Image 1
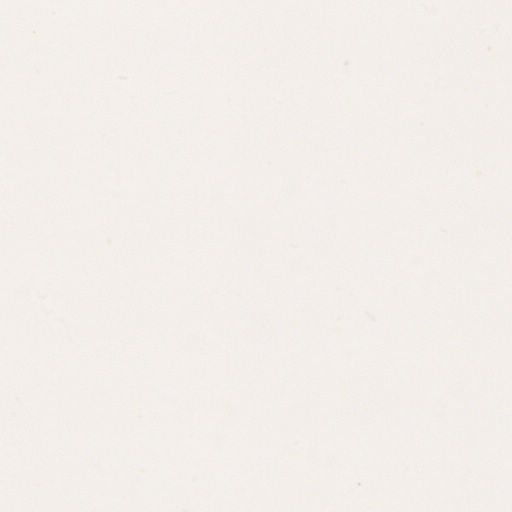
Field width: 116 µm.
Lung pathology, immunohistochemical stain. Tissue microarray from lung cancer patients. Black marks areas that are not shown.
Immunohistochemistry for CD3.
Labeled "background".
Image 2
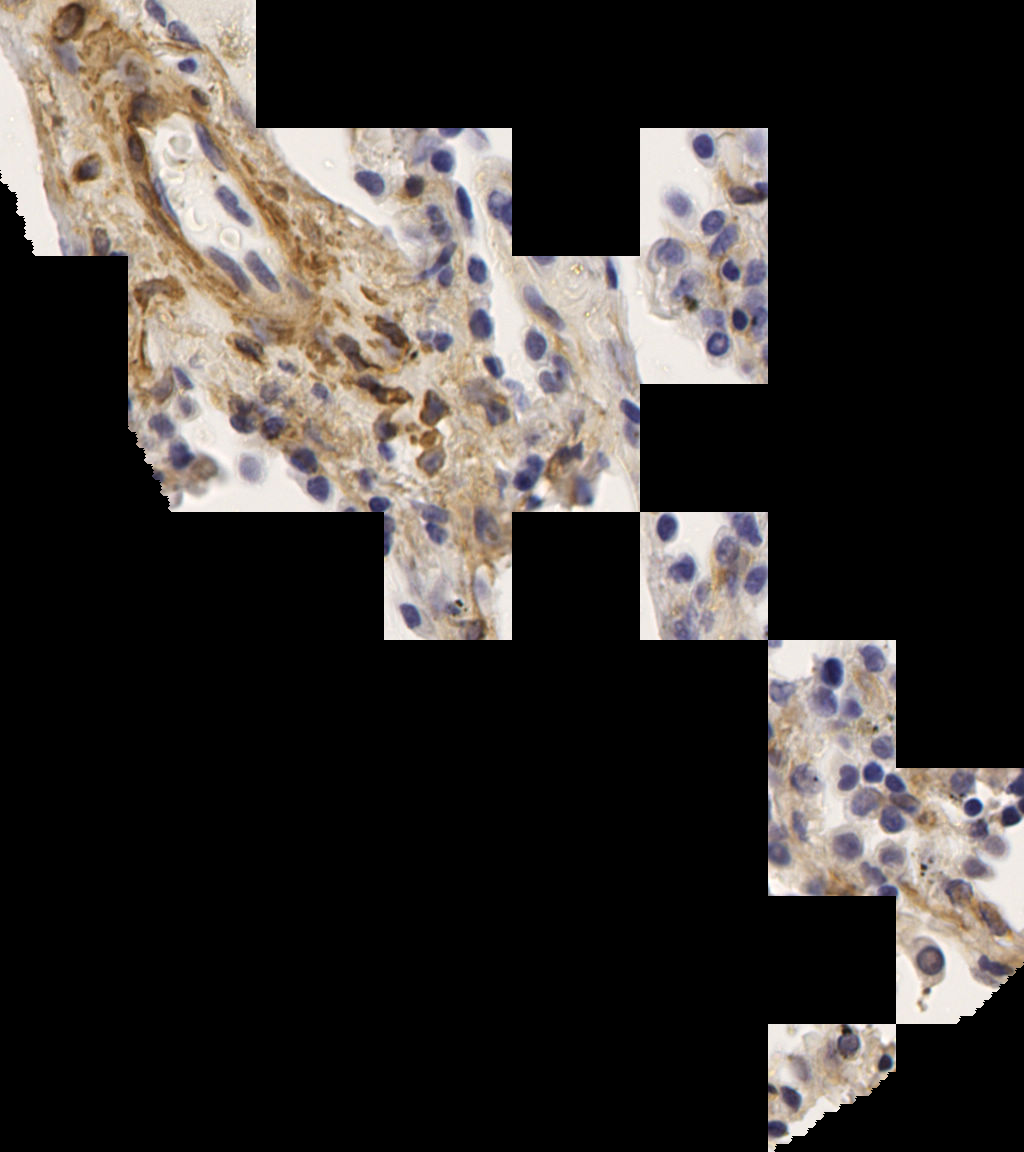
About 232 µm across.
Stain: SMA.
Predominantly alveoli.
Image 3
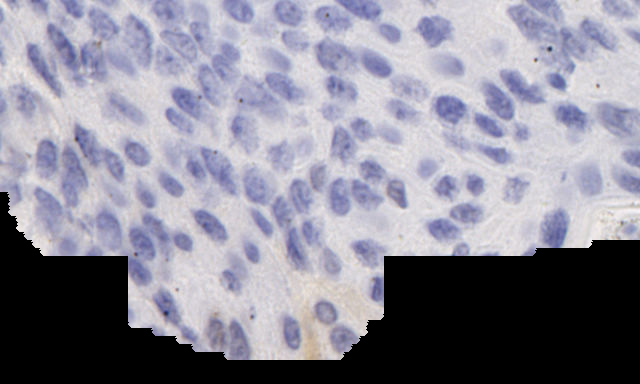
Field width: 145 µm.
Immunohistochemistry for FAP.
This field shows tumor cells.
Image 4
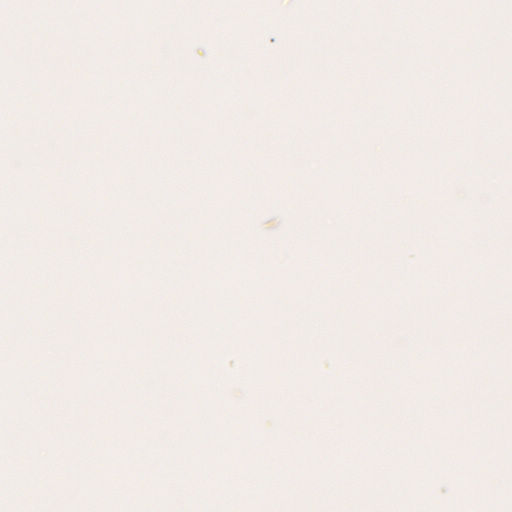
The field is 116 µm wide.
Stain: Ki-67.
Labeled "background".